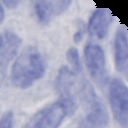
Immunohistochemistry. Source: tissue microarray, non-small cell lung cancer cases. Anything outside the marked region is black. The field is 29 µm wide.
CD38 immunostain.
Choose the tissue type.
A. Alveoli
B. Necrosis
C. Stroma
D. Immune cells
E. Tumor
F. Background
E. Tumor